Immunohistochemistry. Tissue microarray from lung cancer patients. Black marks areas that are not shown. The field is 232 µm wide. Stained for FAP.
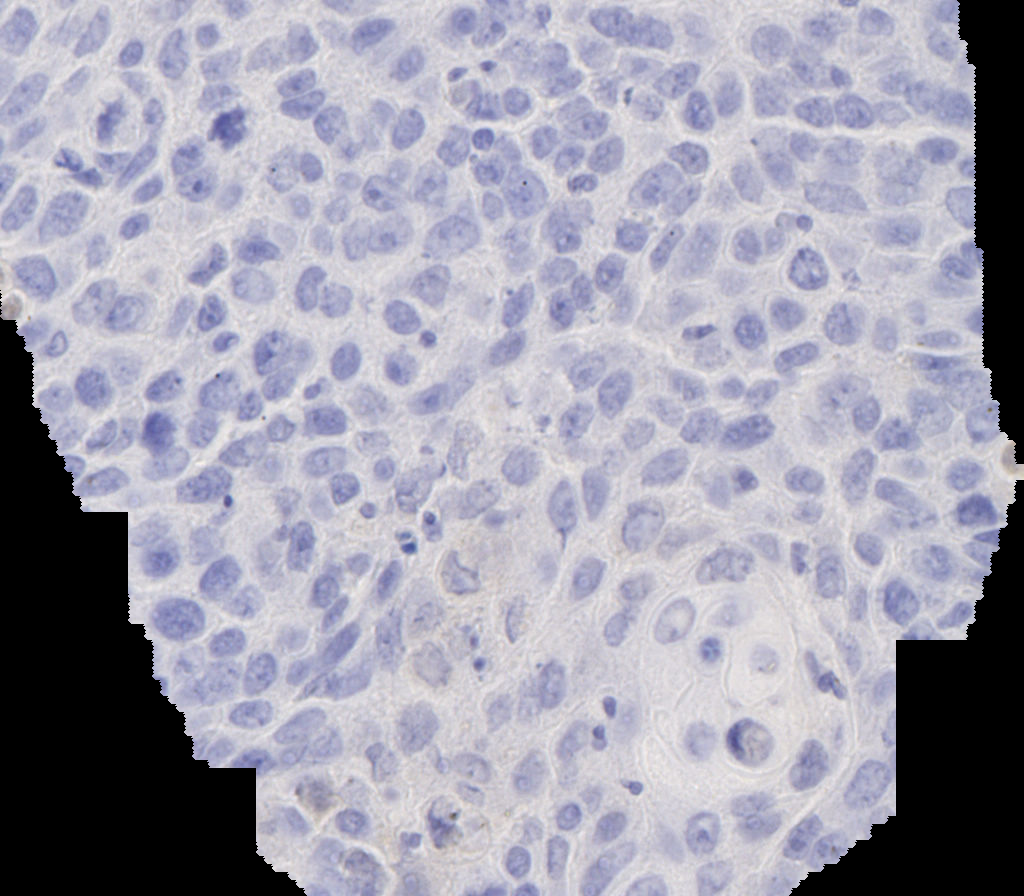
Tissue type: tumor.